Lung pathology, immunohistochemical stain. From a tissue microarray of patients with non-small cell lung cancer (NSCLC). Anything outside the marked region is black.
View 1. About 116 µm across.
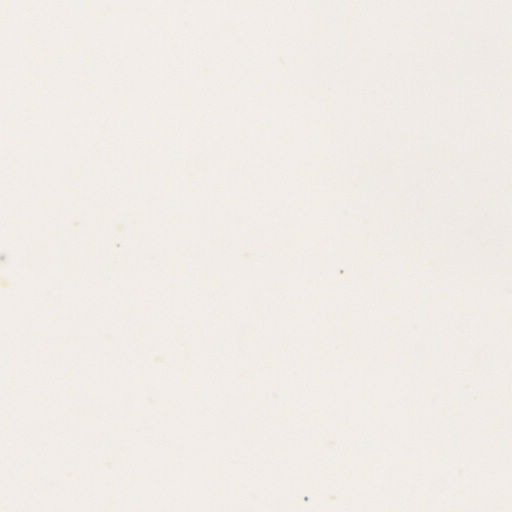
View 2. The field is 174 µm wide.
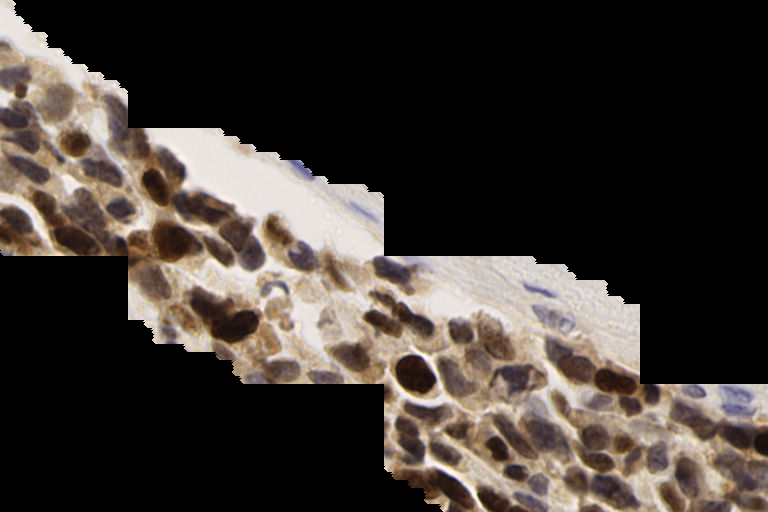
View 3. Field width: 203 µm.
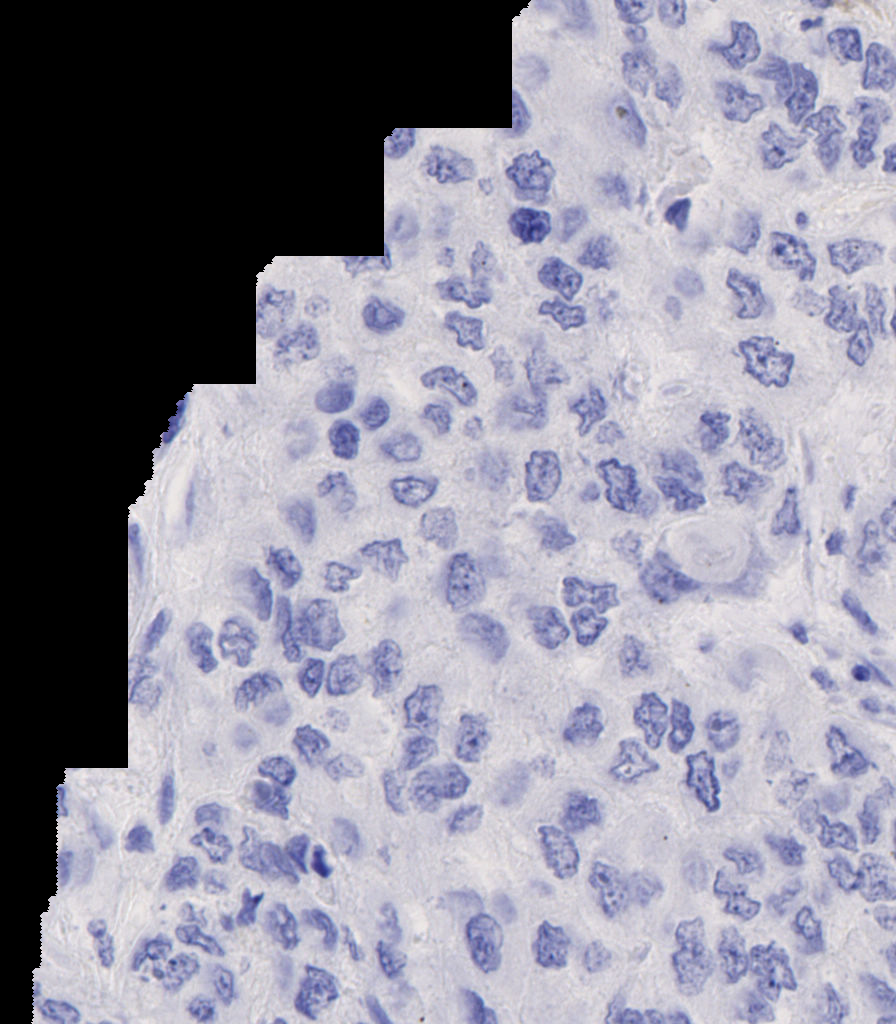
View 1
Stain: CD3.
Tissue type: background.
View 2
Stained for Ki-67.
Predominantly tumor cells.
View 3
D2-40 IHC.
Tumor cells.